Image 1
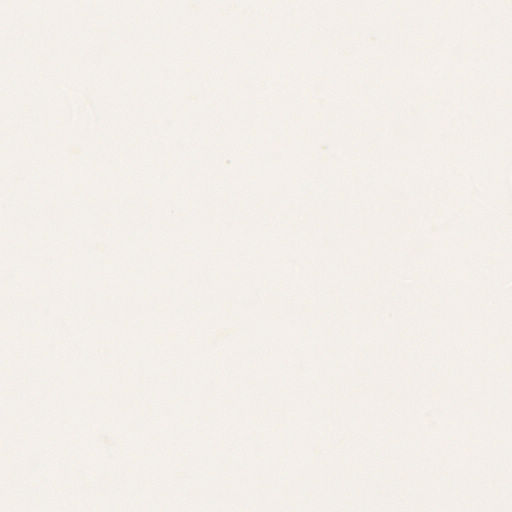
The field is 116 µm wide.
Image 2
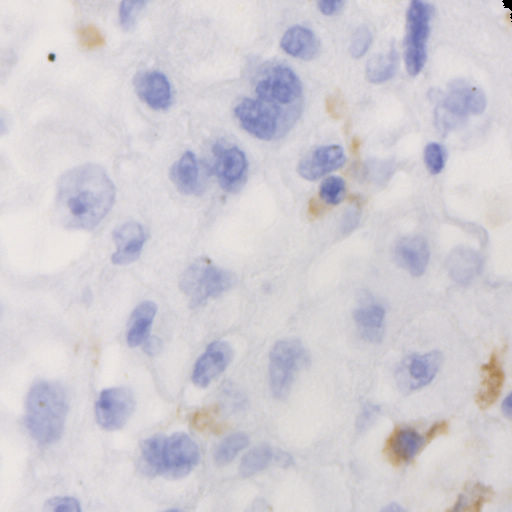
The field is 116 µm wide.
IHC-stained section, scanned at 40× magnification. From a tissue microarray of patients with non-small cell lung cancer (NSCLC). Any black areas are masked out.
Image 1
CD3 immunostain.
Tissue type: background.
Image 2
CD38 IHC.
The region was marked as tumor cells.